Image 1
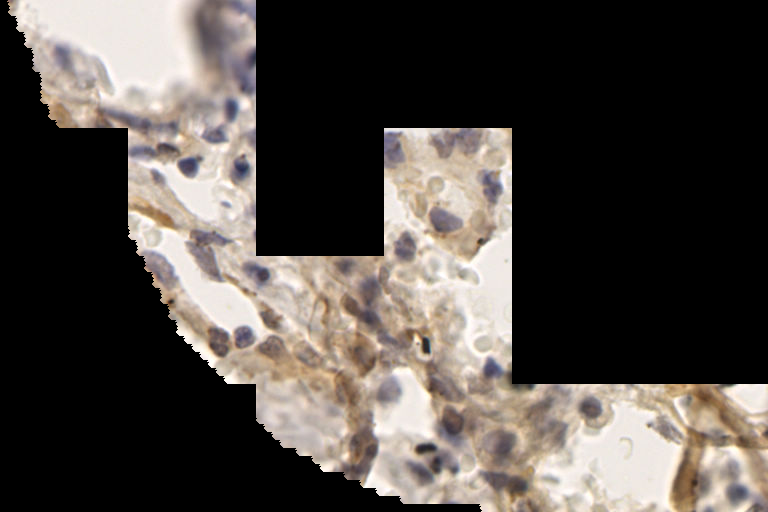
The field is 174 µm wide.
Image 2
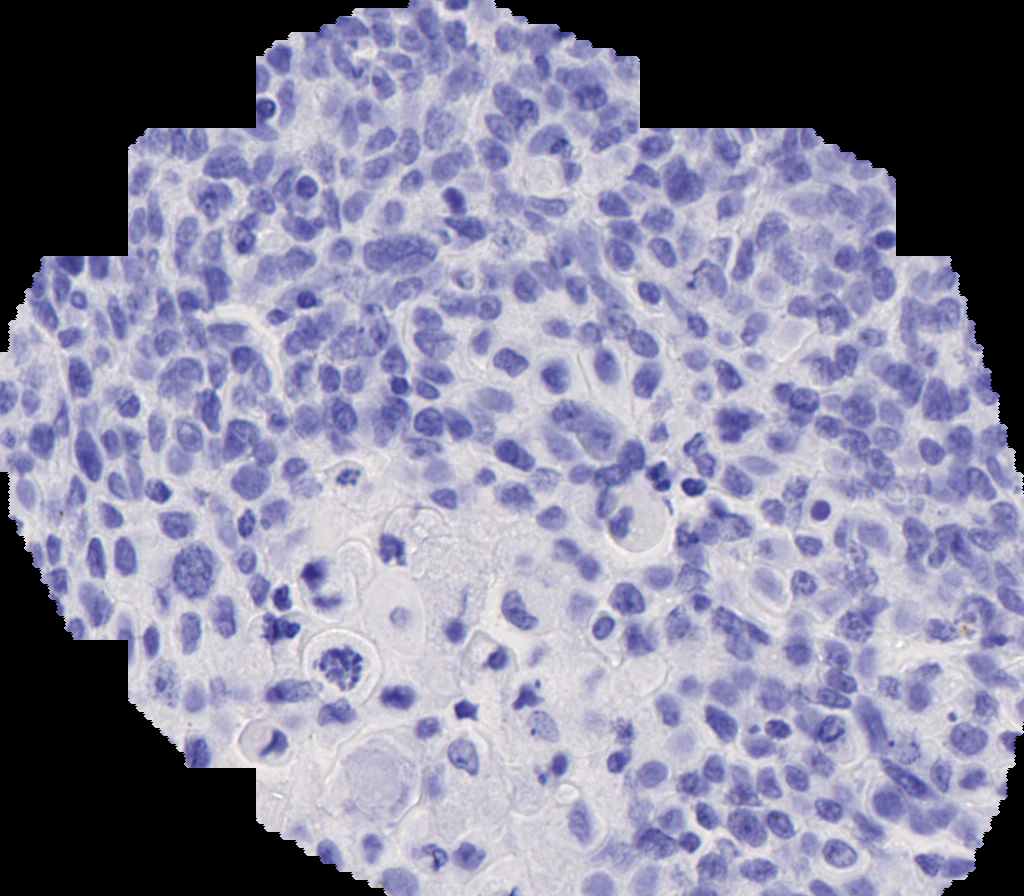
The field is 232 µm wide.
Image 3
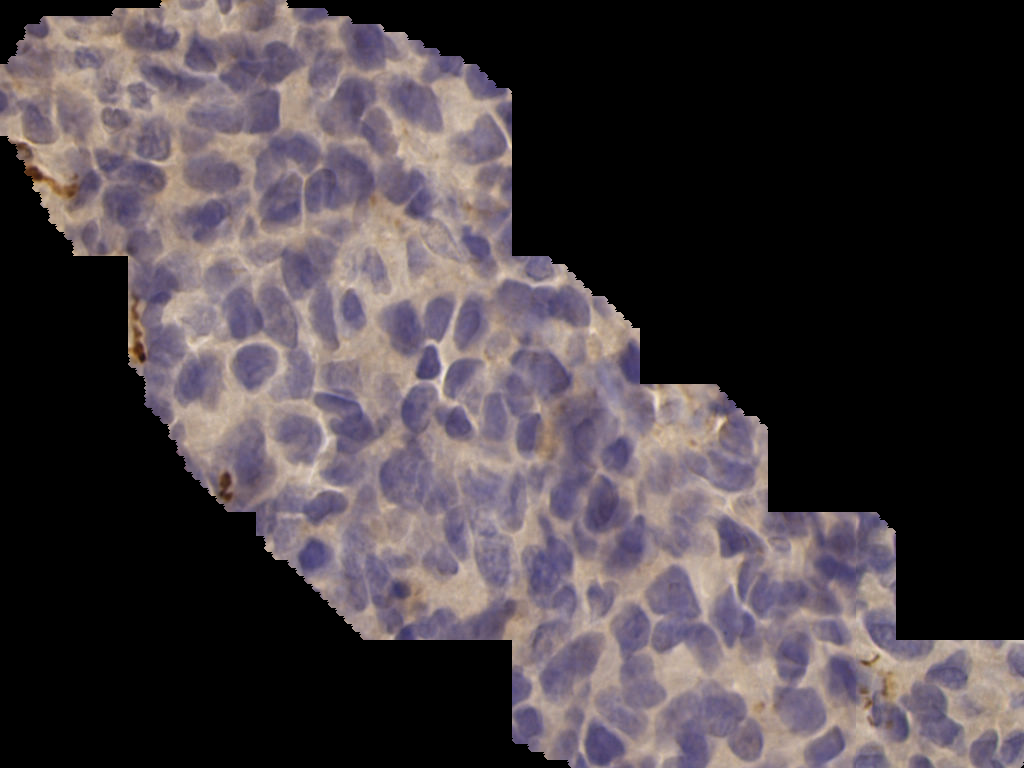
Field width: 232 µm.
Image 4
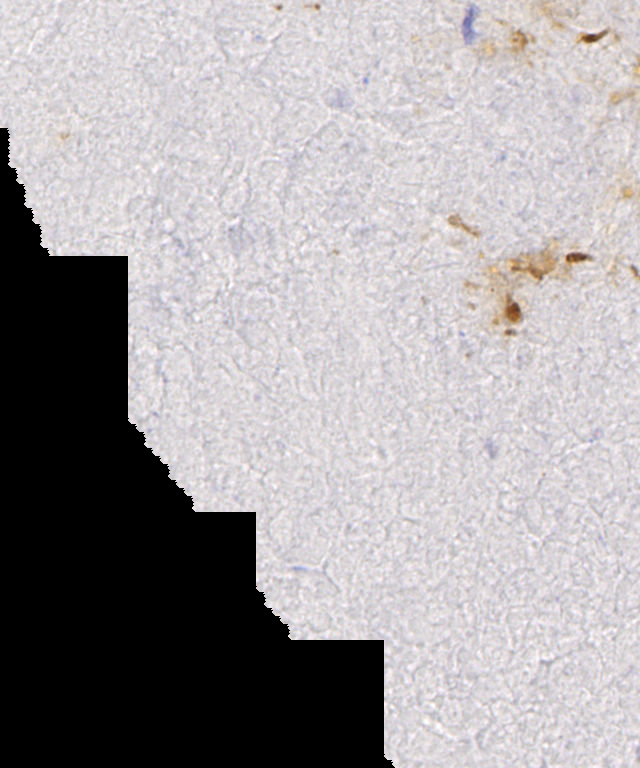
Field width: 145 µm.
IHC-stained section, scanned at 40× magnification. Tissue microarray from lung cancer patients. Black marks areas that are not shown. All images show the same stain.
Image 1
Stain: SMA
Tissue: alveoli
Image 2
Tissue: tumor
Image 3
Tissue: tumor
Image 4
Tissue: necrosis